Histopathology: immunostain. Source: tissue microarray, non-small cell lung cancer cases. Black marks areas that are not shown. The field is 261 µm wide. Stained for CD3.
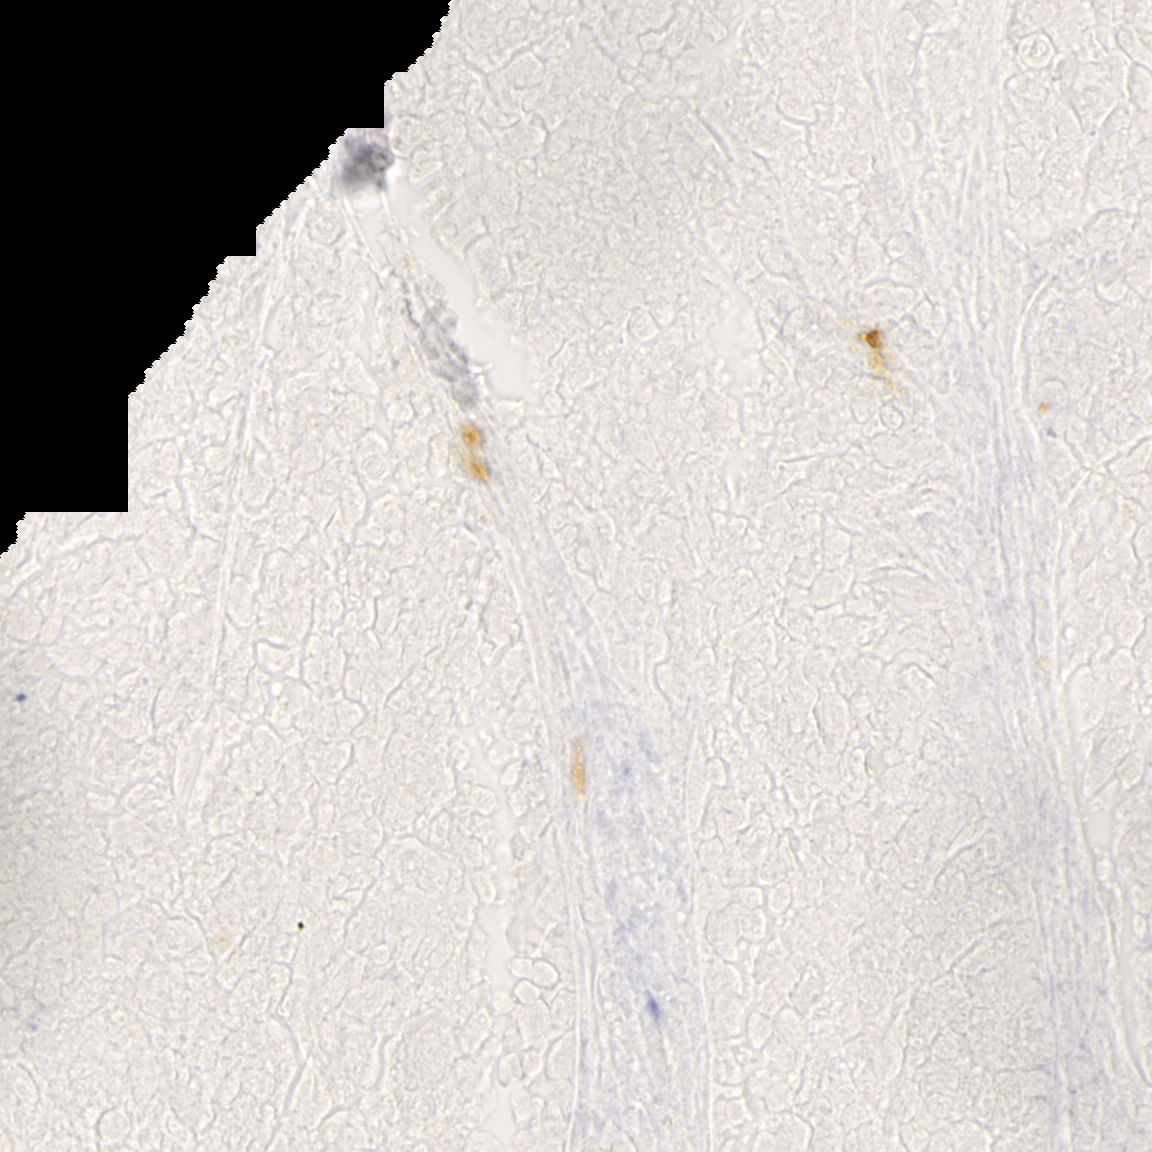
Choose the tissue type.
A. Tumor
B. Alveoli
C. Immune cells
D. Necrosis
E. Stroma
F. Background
D. Necrosis